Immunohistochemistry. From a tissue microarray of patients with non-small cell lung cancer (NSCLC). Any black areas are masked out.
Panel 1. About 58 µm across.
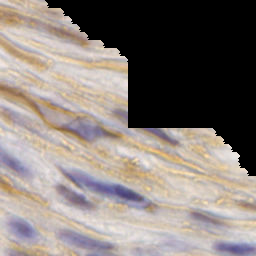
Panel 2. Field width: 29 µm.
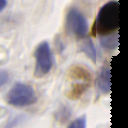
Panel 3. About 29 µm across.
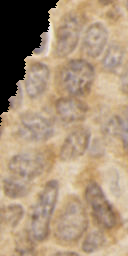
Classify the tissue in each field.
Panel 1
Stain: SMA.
Stroma.
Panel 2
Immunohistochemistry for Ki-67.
Alveolar tissue.
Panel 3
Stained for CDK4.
Tumor.